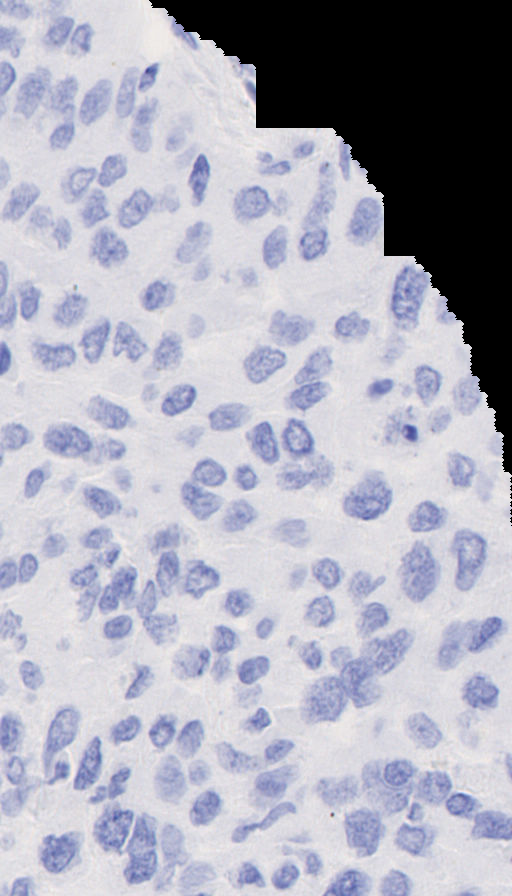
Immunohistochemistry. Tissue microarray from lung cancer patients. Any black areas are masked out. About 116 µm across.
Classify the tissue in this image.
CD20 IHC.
Tumor cells.